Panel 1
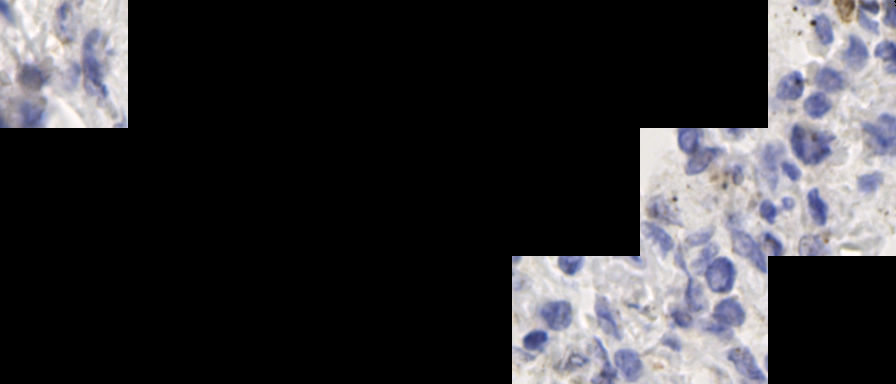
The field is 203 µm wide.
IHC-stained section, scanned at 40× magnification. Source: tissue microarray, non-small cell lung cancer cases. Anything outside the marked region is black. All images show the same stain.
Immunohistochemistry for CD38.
The field consists mainly of alveoli.
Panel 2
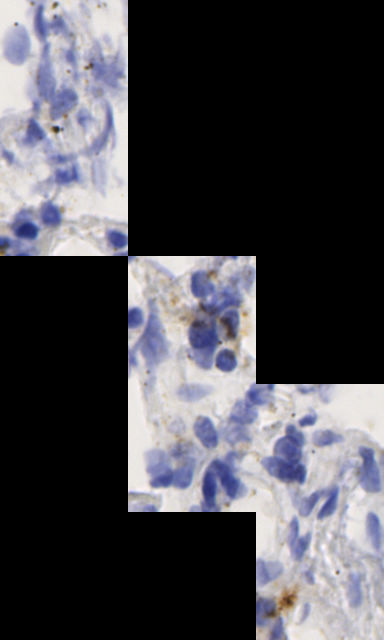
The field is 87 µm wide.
Predominantly alveoli.